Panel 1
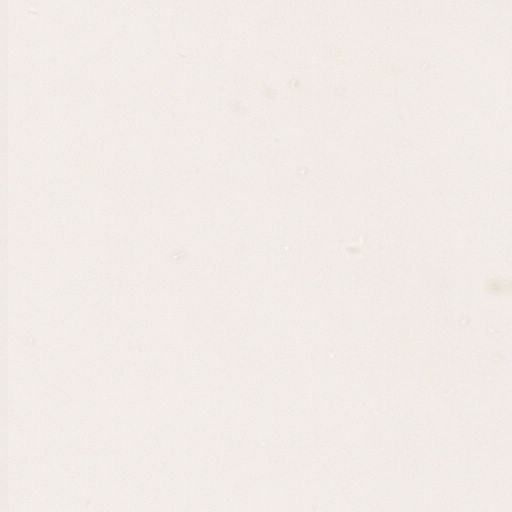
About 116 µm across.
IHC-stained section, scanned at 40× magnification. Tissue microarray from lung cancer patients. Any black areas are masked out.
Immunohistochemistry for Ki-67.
Labeled "background".
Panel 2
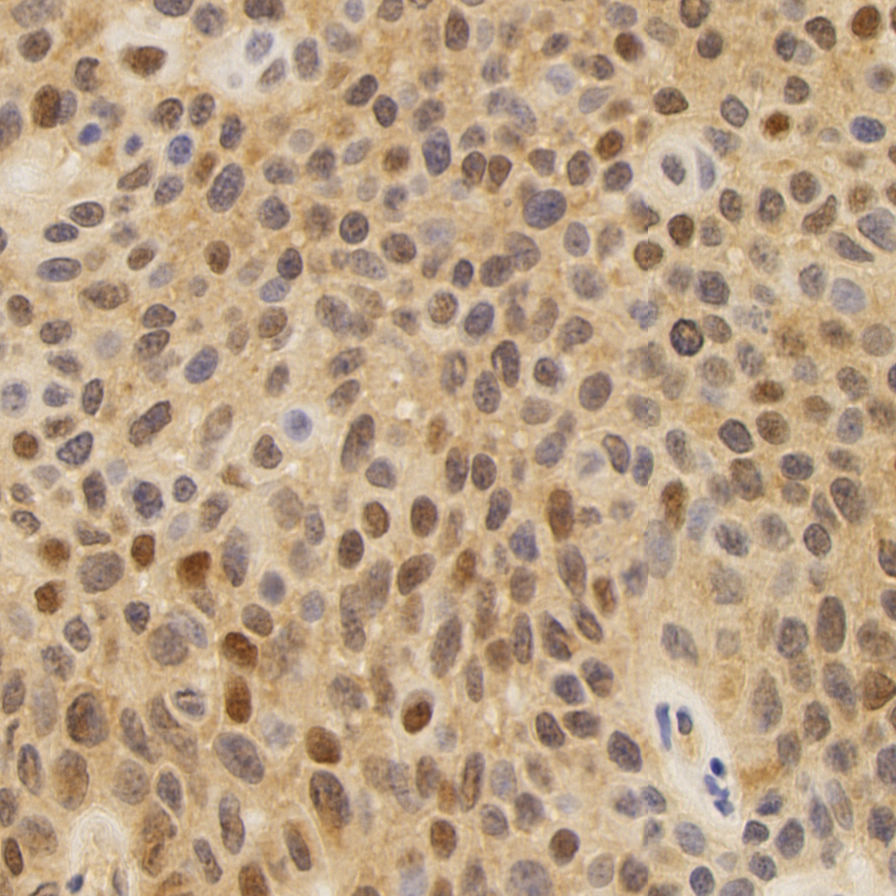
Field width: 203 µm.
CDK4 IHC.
The field consists mainly of tumor tissue.
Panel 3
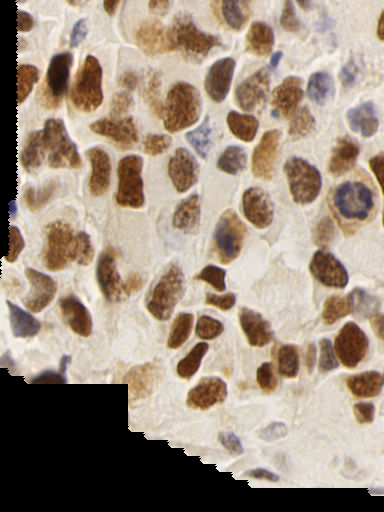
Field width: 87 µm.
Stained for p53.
The region was marked as tumor tissue.
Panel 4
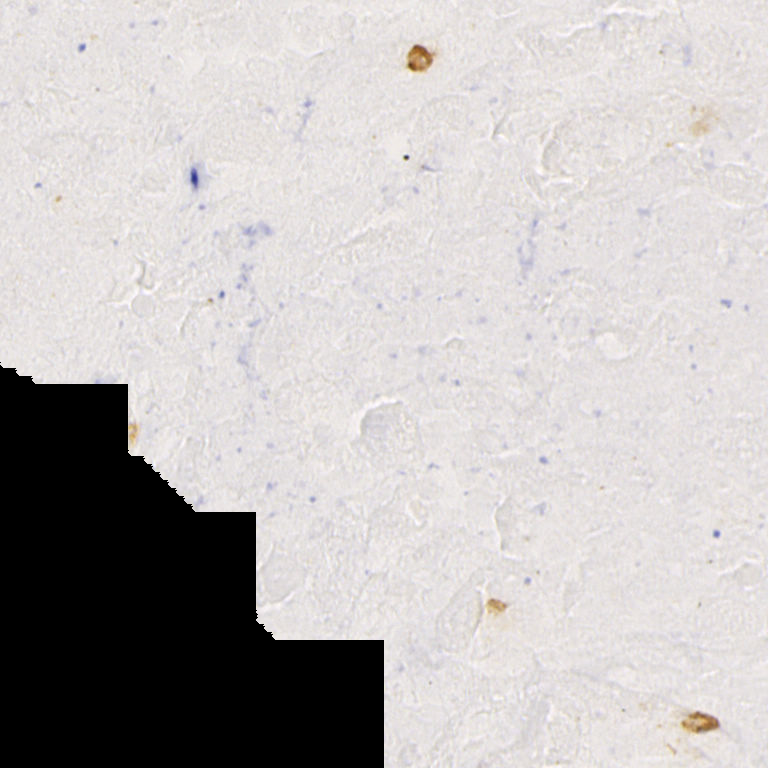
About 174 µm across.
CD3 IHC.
The field consists mainly of necrosis.